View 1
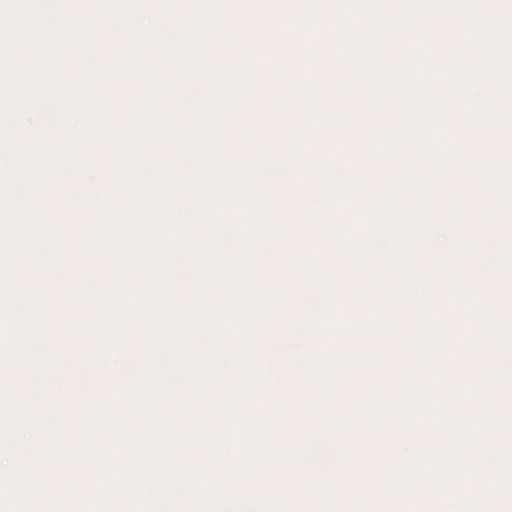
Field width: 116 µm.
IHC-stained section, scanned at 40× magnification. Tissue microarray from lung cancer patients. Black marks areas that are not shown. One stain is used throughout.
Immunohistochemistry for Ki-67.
Labeled "background".
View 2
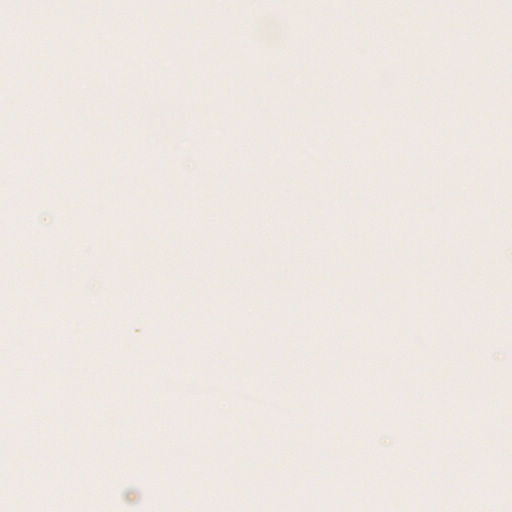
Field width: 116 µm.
Labeled "background".